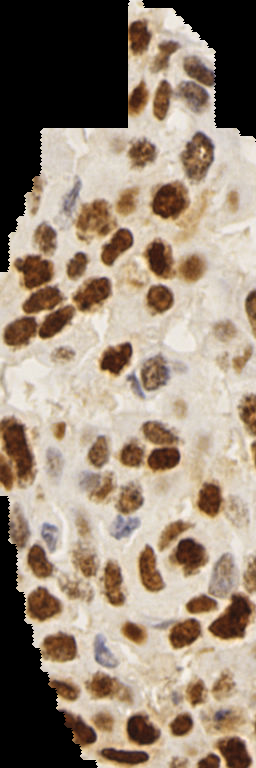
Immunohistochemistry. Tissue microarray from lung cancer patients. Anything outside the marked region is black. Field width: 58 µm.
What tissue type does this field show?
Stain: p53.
Tumor cells.